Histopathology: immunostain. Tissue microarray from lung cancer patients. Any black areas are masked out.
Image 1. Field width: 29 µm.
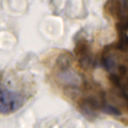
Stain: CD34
Tissue: alveoli
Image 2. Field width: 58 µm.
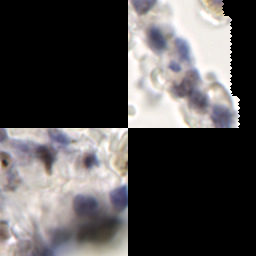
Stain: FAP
Tissue: alveoli